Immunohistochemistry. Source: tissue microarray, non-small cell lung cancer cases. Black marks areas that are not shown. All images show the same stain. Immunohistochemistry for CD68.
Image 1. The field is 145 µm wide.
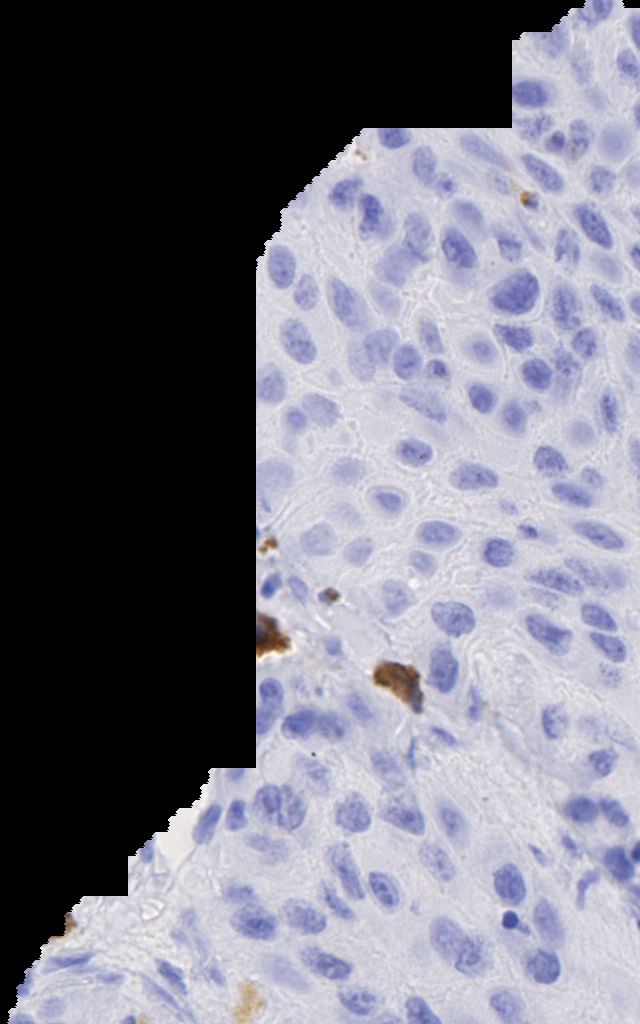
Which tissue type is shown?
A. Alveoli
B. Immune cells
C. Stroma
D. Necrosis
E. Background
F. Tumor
F. Tumor
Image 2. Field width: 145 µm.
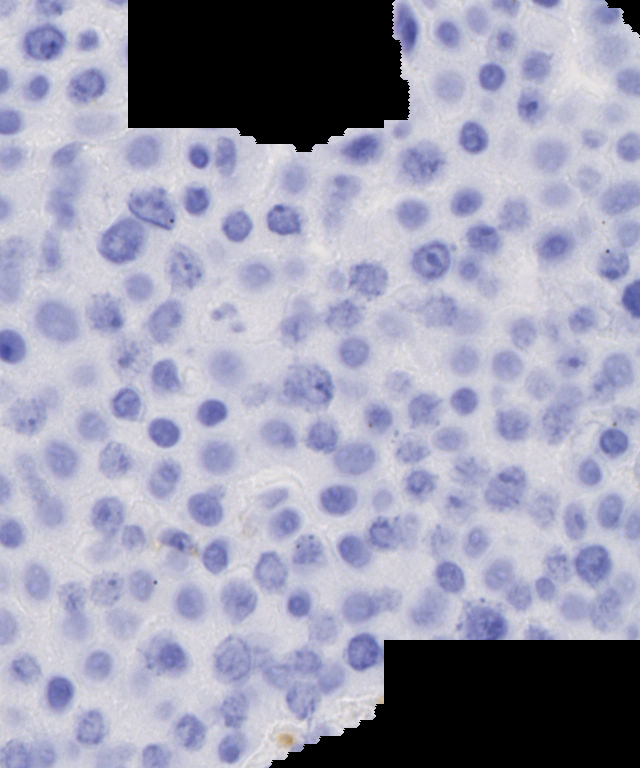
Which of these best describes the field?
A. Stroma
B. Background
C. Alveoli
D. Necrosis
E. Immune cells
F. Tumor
F. Tumor